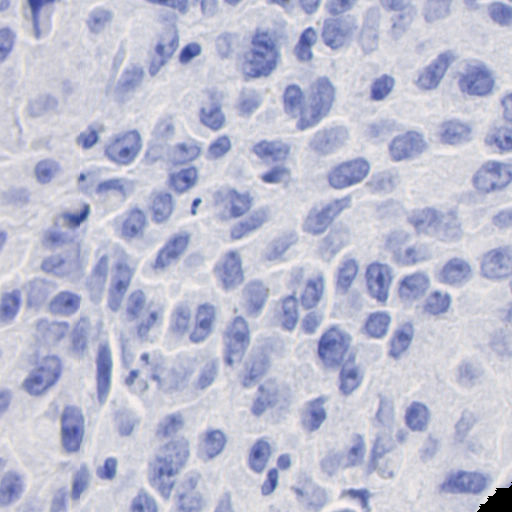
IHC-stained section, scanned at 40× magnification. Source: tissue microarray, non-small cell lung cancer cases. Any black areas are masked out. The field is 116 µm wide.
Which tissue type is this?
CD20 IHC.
Tumor.